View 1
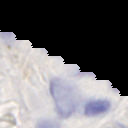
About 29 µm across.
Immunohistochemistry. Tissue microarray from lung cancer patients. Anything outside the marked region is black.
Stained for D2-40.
The region was marked as alveoli.
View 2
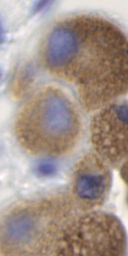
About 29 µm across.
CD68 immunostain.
Tissue type: alveoli.
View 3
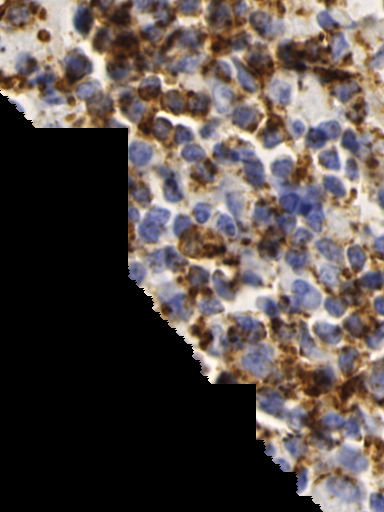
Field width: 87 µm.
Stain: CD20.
The region was marked as immune cells.
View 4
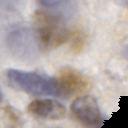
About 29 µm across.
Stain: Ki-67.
The region was marked as tumor cells.
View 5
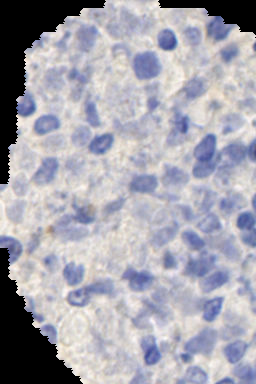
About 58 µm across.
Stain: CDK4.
The region was marked as necrosis.
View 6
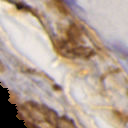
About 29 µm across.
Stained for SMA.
Tissue type: stroma.